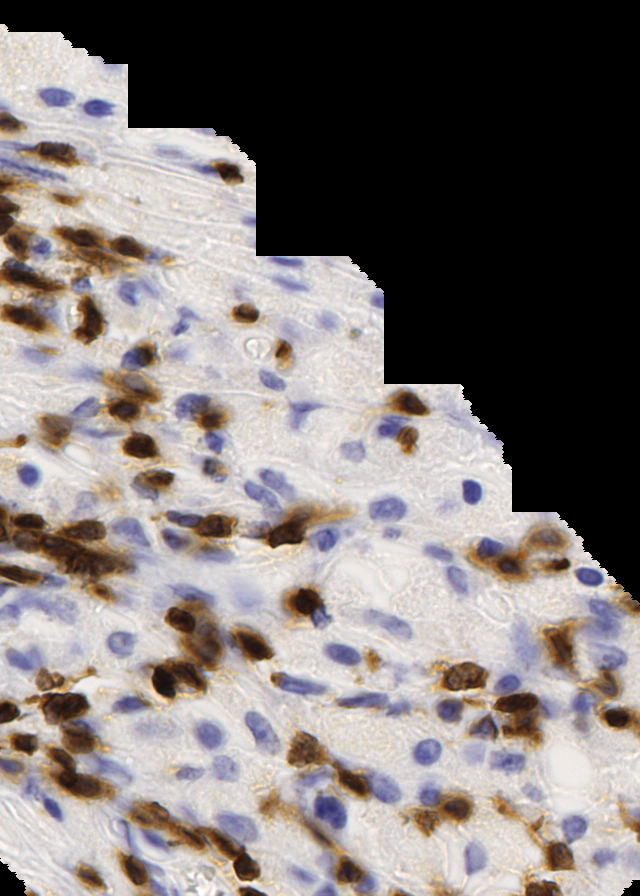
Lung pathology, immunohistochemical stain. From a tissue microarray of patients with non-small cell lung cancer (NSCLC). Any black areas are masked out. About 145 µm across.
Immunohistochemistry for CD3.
This field shows immune cells.